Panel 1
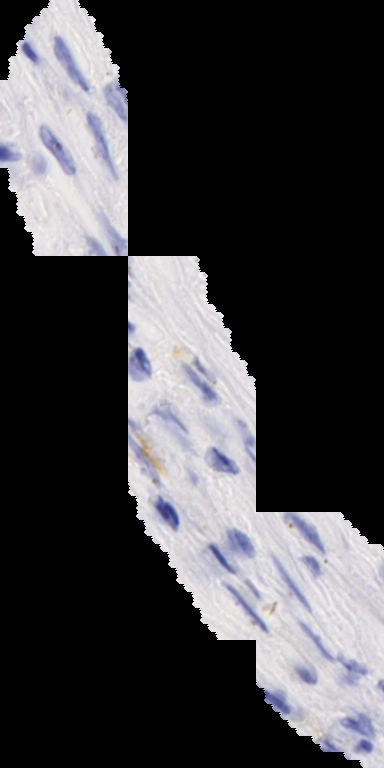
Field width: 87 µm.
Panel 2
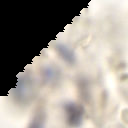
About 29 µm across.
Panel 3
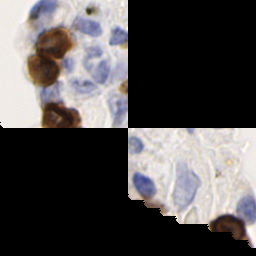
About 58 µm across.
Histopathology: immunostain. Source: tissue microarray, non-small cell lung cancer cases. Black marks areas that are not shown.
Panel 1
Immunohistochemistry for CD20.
The region was marked as stroma.
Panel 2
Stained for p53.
Alveolar tissue.
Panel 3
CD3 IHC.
Predominantly alveolar tissue.